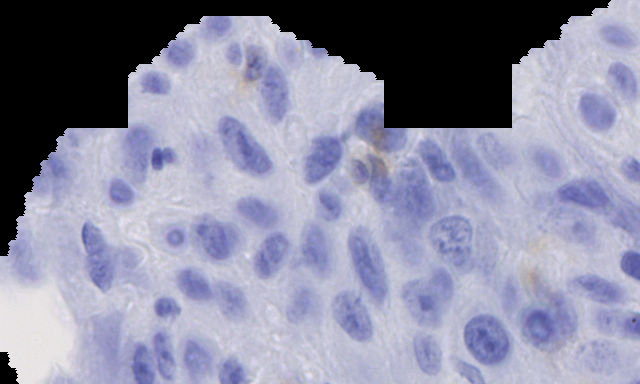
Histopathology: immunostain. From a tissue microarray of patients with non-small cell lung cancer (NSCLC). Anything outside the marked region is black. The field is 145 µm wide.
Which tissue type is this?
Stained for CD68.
Tumor.